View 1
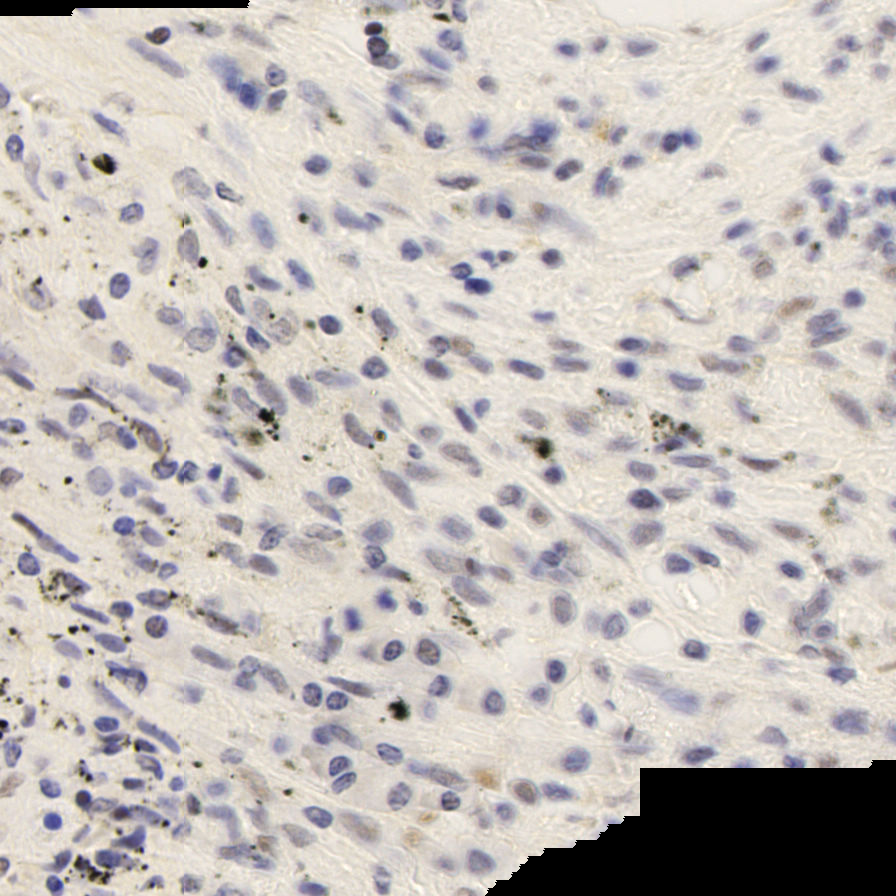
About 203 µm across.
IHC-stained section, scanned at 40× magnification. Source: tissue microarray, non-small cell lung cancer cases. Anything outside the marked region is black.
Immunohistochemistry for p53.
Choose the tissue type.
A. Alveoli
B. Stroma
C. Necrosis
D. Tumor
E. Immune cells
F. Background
B. Stroma
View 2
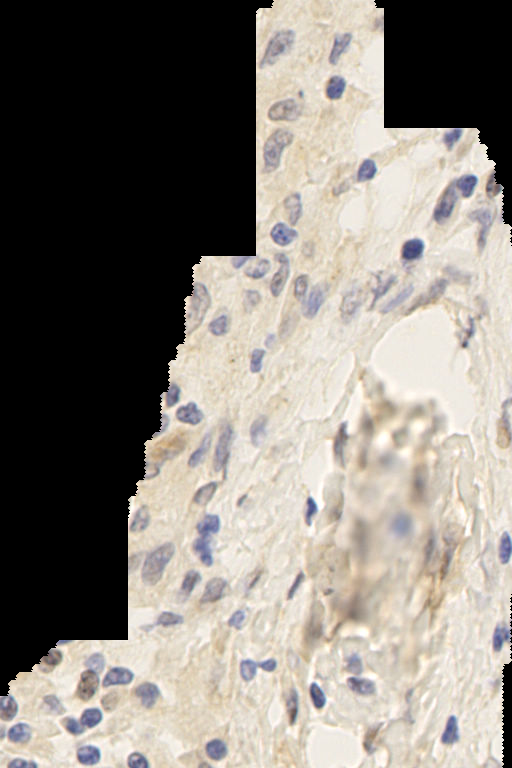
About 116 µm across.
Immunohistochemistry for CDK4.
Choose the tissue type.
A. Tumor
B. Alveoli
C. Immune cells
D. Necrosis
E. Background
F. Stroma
F. Stroma